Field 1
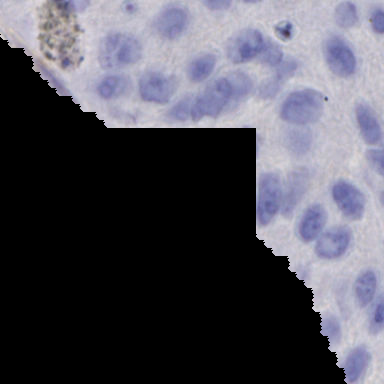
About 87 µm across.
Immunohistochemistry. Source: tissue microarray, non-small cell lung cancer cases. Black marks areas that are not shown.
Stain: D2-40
Tissue: tumor
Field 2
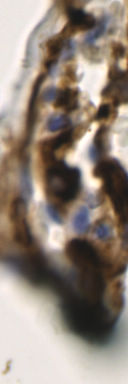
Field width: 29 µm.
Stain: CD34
Tissue: alveoli